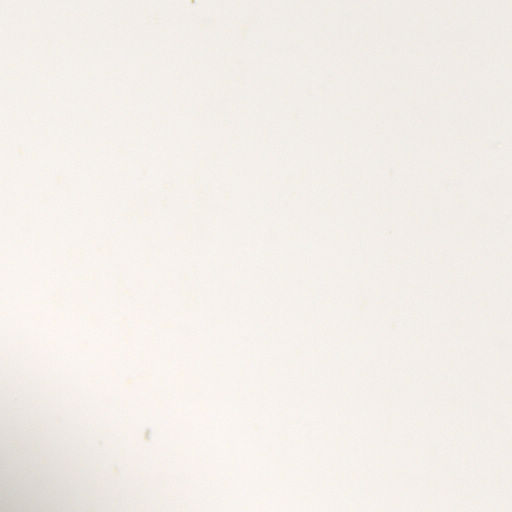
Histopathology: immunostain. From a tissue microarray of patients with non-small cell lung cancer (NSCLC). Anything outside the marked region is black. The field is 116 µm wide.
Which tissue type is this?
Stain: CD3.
Background.